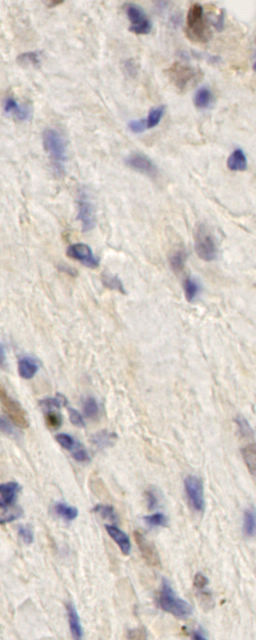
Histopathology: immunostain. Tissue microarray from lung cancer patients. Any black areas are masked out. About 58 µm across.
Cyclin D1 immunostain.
The region was marked as stromal tissue.